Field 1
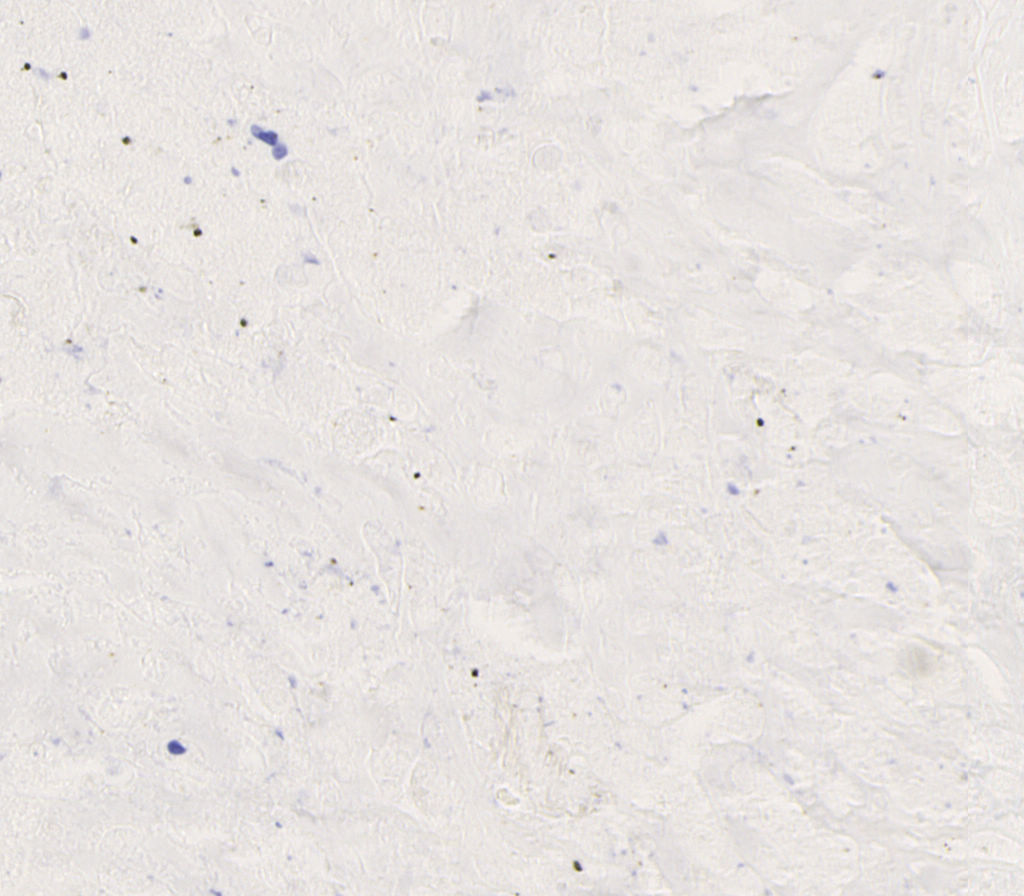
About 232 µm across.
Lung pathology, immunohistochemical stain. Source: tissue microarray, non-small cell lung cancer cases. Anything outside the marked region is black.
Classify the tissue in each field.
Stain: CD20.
Necrosis.
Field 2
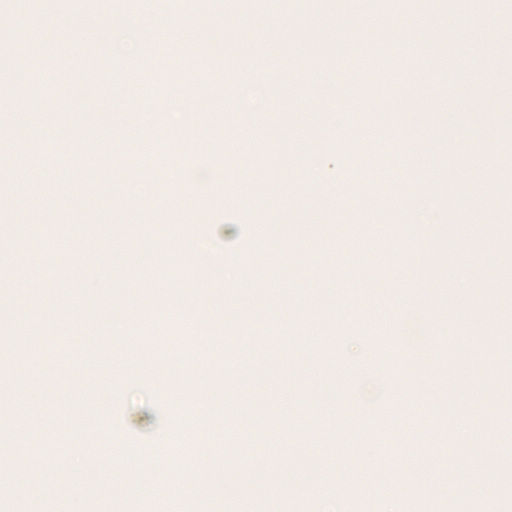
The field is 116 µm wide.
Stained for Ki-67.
Background.